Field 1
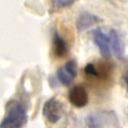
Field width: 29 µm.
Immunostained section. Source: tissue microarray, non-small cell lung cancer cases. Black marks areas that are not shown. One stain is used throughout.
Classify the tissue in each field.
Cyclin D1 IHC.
Alveolar tissue.
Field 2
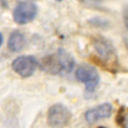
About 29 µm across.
Alveolar tissue.
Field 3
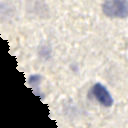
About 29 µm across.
Necrotic tissue.